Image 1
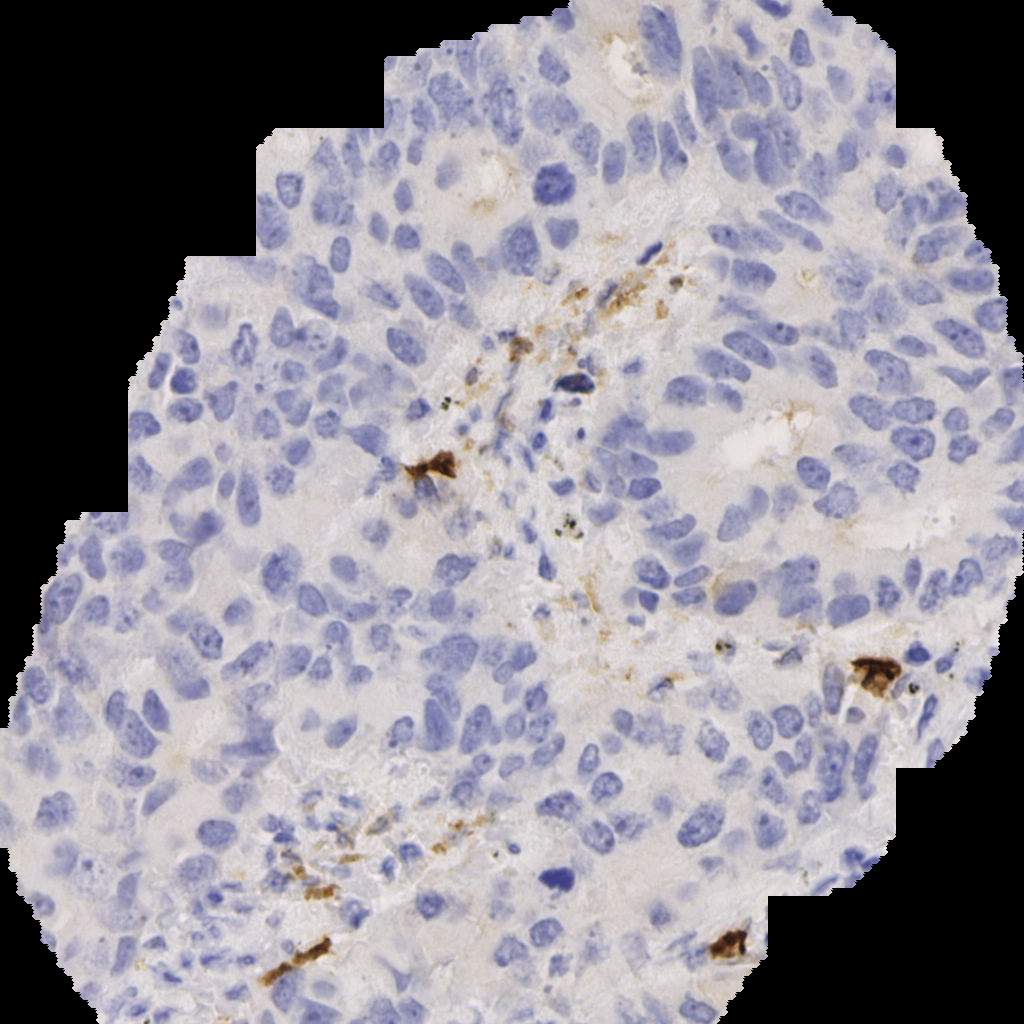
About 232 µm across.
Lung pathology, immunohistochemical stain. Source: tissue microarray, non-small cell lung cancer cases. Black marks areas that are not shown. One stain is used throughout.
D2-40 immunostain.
The field consists mainly of tumor tissue.
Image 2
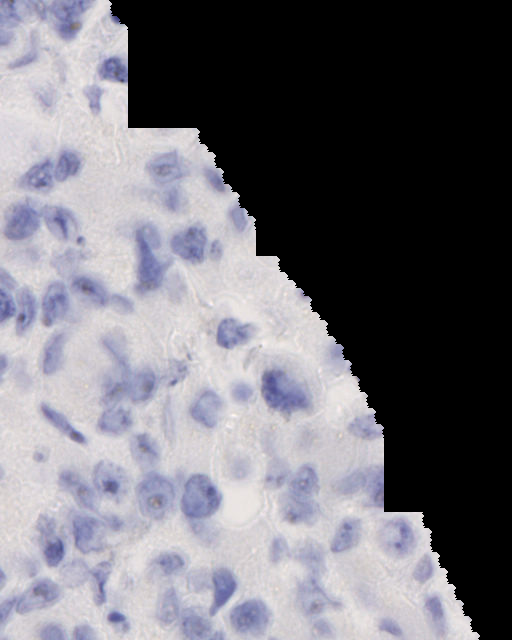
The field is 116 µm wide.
Predominantly tumor tissue.
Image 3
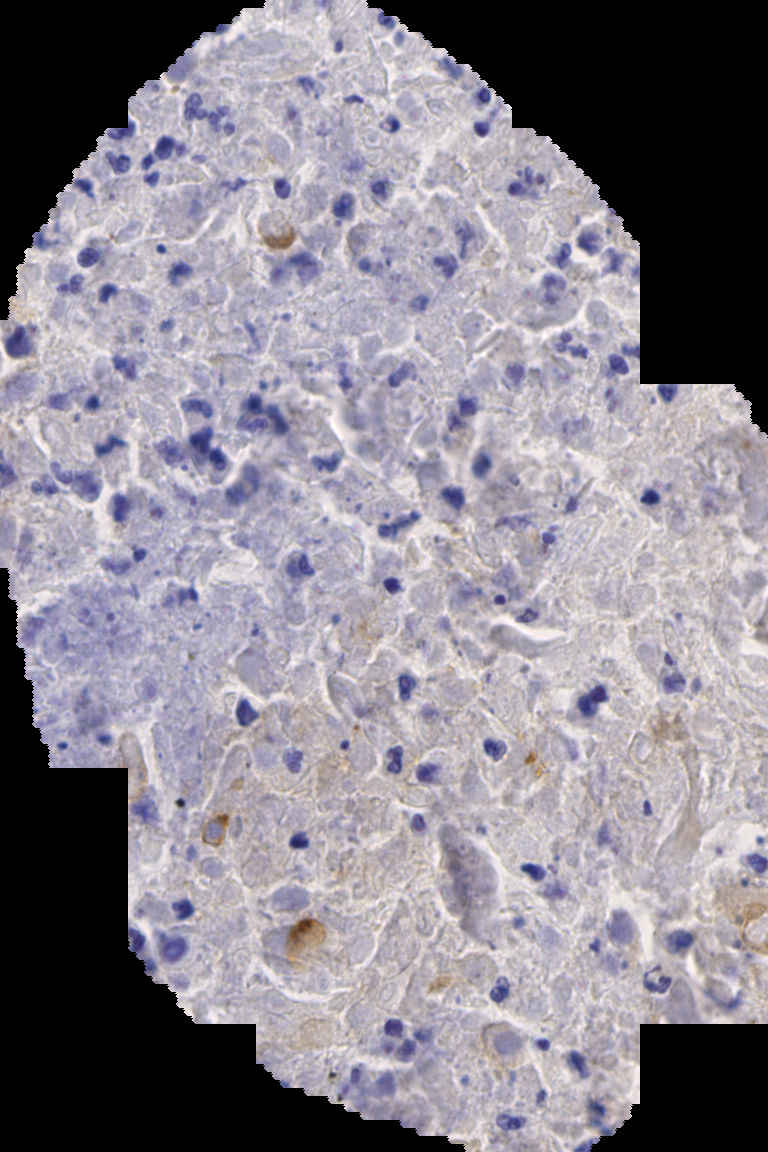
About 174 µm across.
Tissue type: necrotic tissue.
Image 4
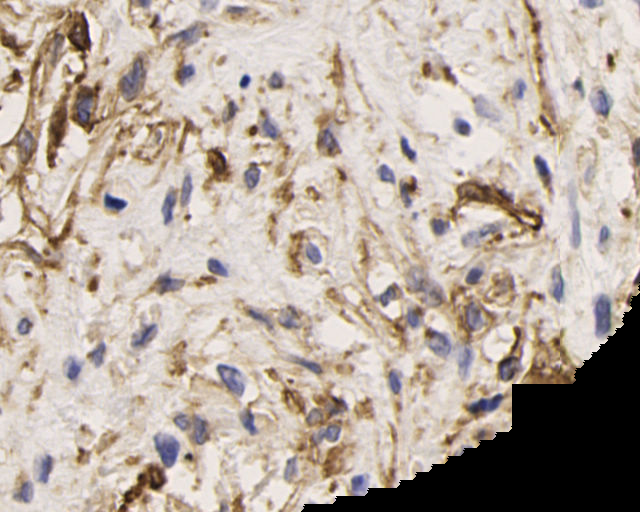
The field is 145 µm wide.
The field consists mainly of stroma.